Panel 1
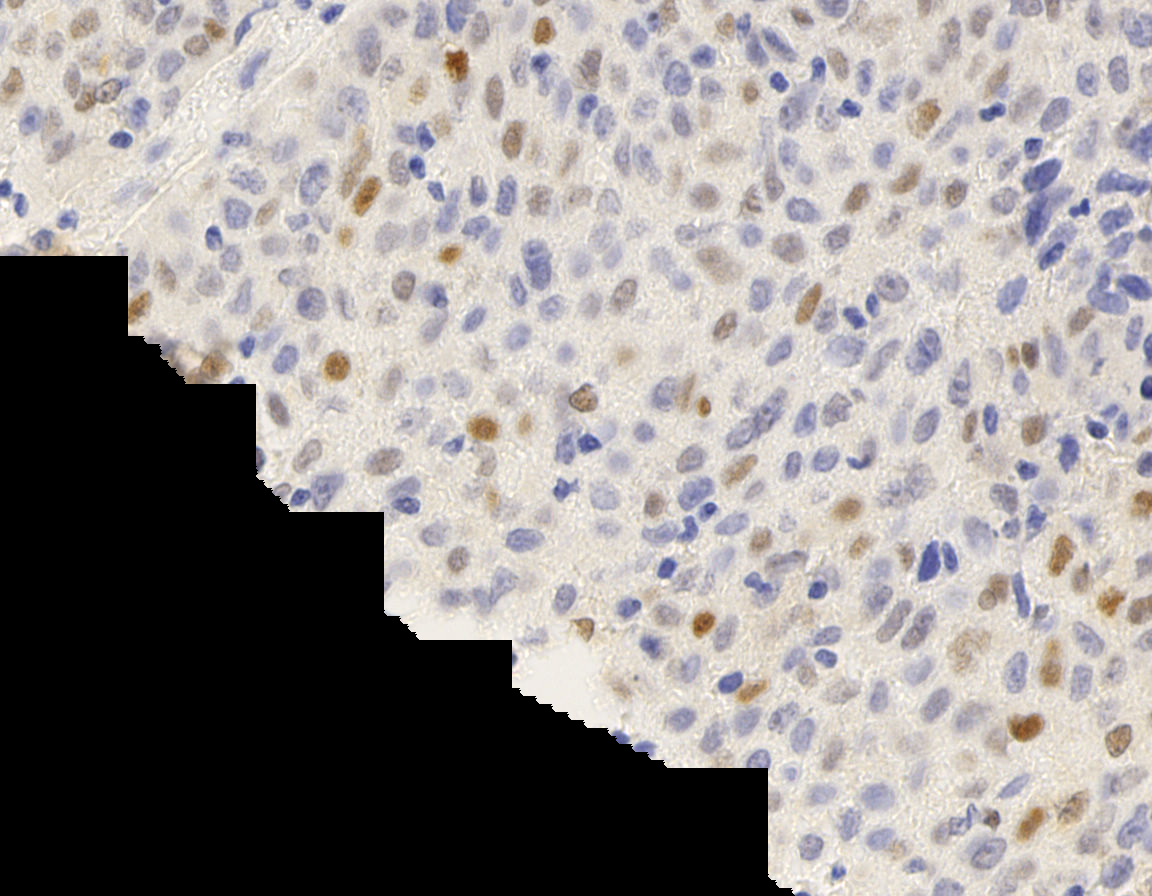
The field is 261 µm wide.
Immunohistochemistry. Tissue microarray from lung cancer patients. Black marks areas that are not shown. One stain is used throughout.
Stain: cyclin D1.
This field shows tumor.
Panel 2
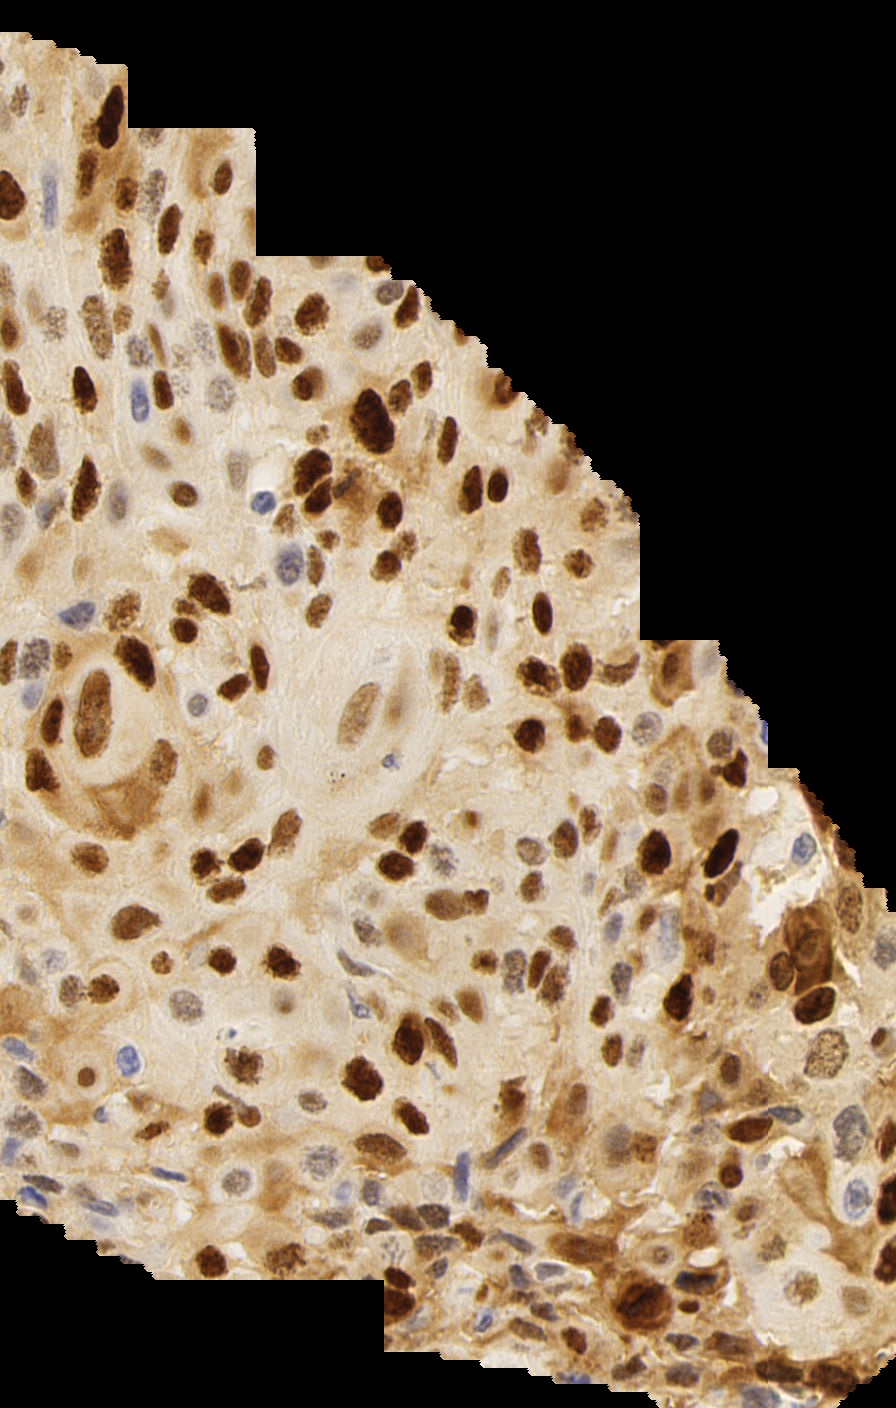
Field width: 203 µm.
This field shows tumor.
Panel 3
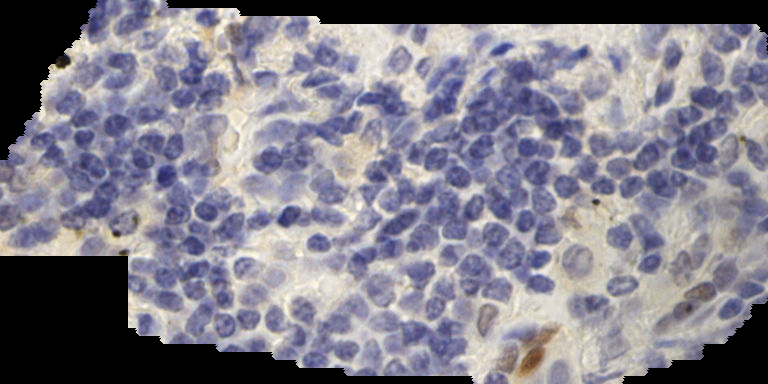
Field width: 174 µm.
The region was marked as immune cells.